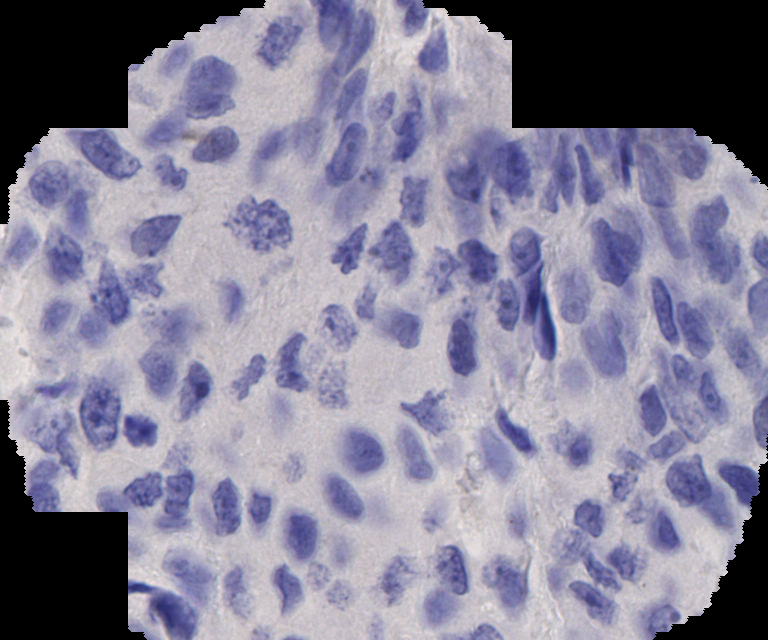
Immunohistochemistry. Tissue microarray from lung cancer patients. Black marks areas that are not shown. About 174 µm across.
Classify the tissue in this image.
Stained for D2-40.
Tumor cells.